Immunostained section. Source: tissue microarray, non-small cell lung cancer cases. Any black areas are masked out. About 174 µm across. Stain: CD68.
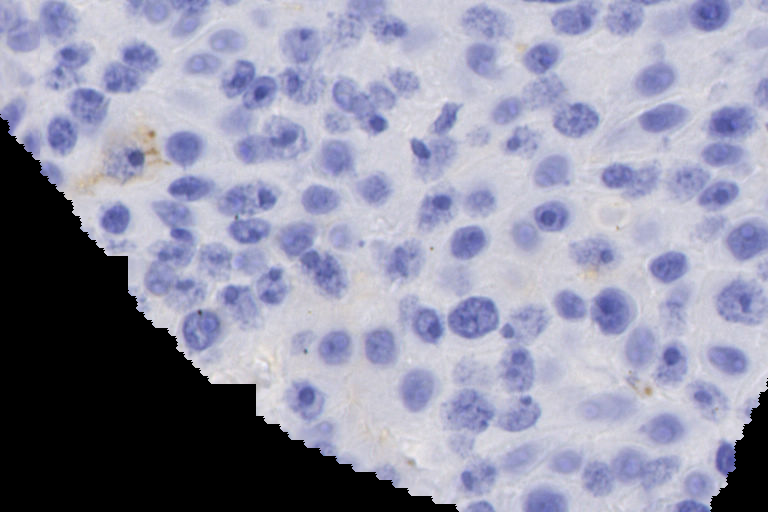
The region was marked as tumor.